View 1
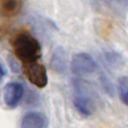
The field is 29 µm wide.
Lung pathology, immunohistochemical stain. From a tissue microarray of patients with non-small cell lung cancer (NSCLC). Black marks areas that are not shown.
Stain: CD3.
This field shows alveoli.
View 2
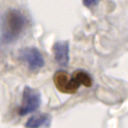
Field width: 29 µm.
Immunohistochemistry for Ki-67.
This field shows alveoli.
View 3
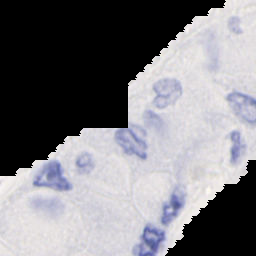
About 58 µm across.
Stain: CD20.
Tissue type: tumor cells.
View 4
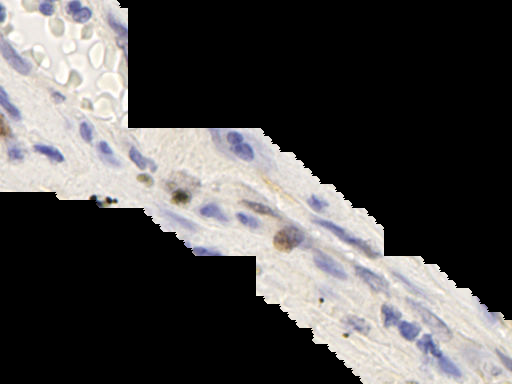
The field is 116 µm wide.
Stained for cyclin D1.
The region was marked as stromal tissue.